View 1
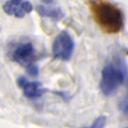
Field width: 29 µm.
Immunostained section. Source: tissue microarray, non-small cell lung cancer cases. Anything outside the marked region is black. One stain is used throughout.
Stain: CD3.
This field shows alveolar tissue.
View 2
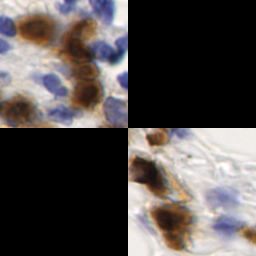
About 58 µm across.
Alveolar tissue.